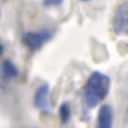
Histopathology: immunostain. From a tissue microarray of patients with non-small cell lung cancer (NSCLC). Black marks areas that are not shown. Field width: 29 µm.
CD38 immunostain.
{"tissue": "alveoli"}